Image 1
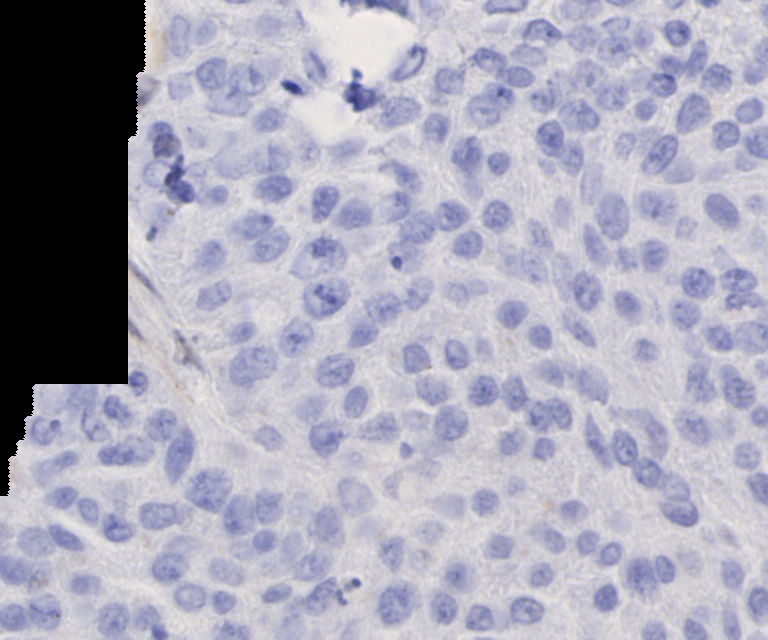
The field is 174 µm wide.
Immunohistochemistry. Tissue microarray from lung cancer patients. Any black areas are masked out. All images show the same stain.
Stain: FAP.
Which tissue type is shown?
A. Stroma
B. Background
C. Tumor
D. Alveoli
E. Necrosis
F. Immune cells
C. Tumor
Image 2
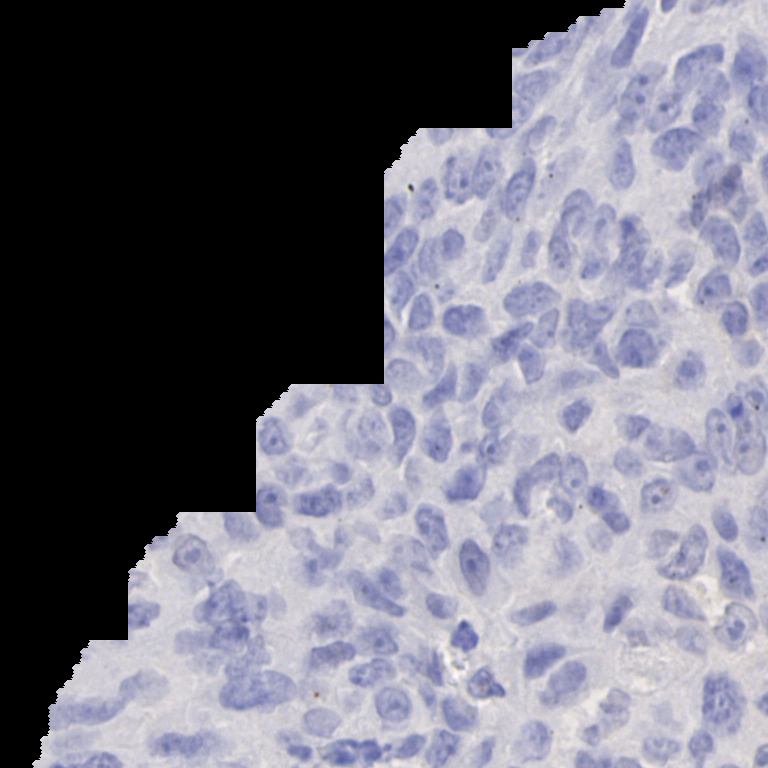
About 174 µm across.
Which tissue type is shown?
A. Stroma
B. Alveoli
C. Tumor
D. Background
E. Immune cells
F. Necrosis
C. Tumor